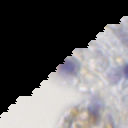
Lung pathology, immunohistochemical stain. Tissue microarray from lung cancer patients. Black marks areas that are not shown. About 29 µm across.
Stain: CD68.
Tissue type: alveolar tissue.